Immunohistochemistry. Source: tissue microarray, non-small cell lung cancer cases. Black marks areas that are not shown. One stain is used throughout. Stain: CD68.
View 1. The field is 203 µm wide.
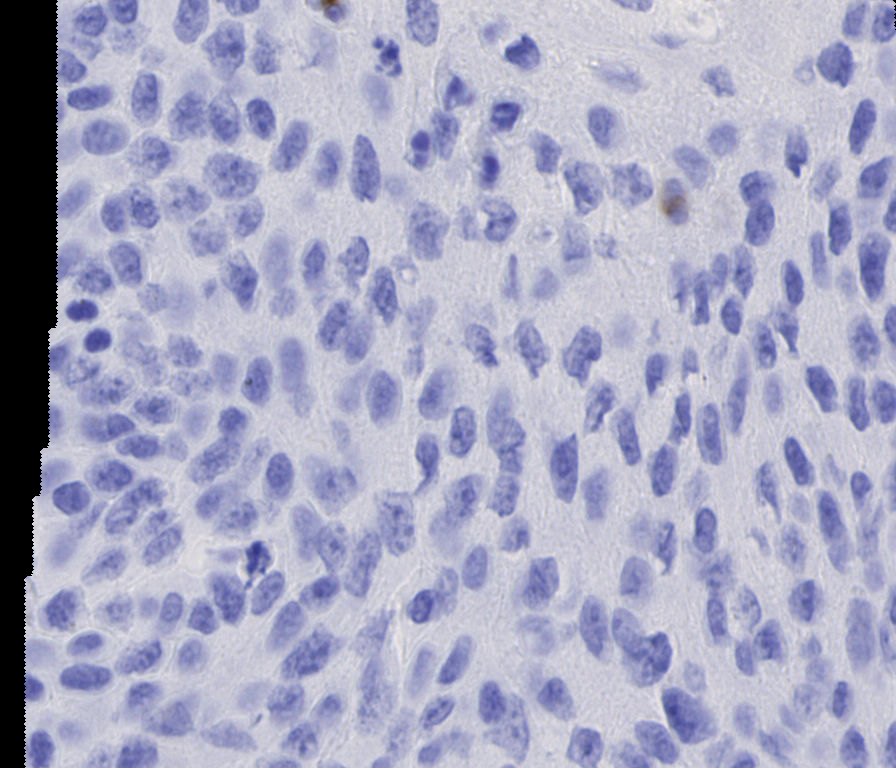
Predominantly tumor tissue.
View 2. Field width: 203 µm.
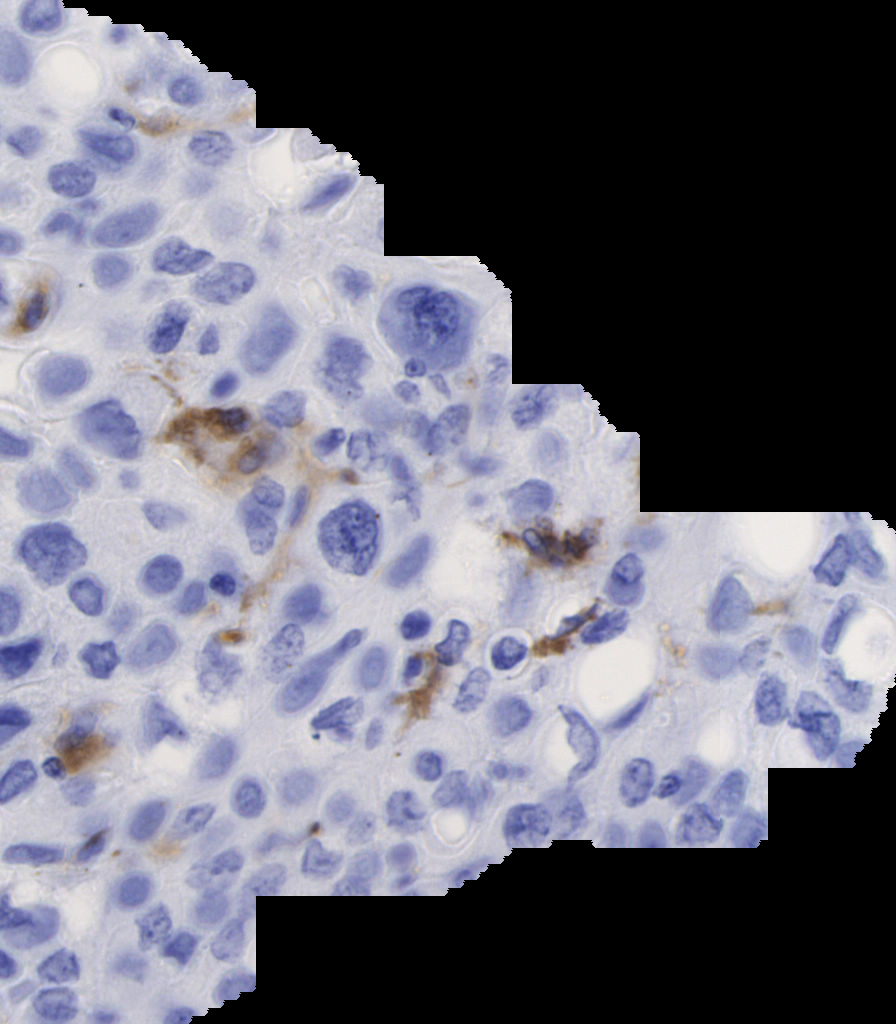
Predominantly tumor tissue.